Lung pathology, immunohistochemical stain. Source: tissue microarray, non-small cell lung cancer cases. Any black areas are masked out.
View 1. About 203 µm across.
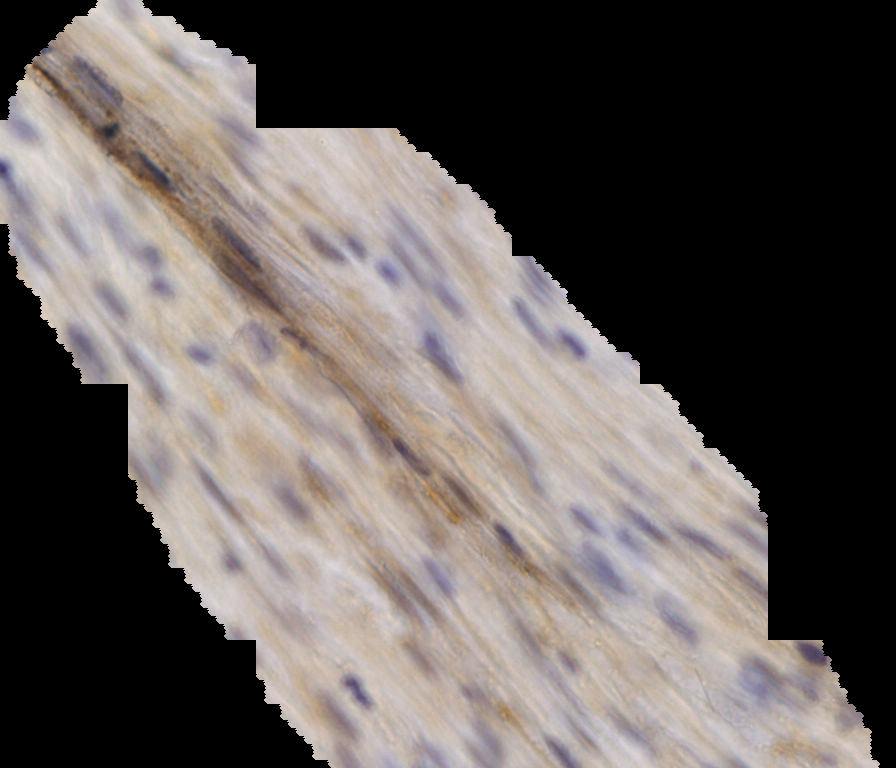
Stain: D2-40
Tissue: stroma
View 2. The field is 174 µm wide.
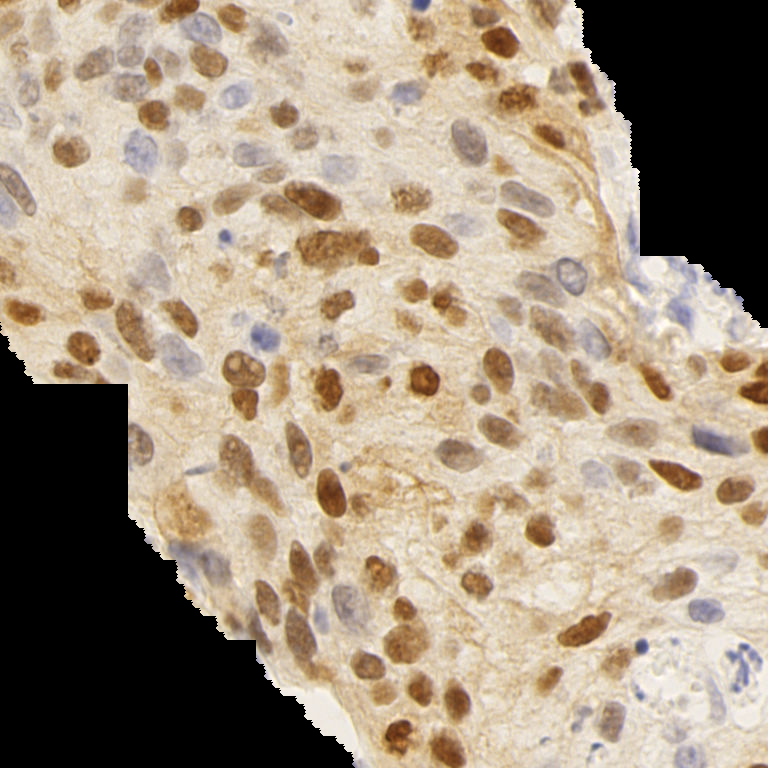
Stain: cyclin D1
Tissue: tumor